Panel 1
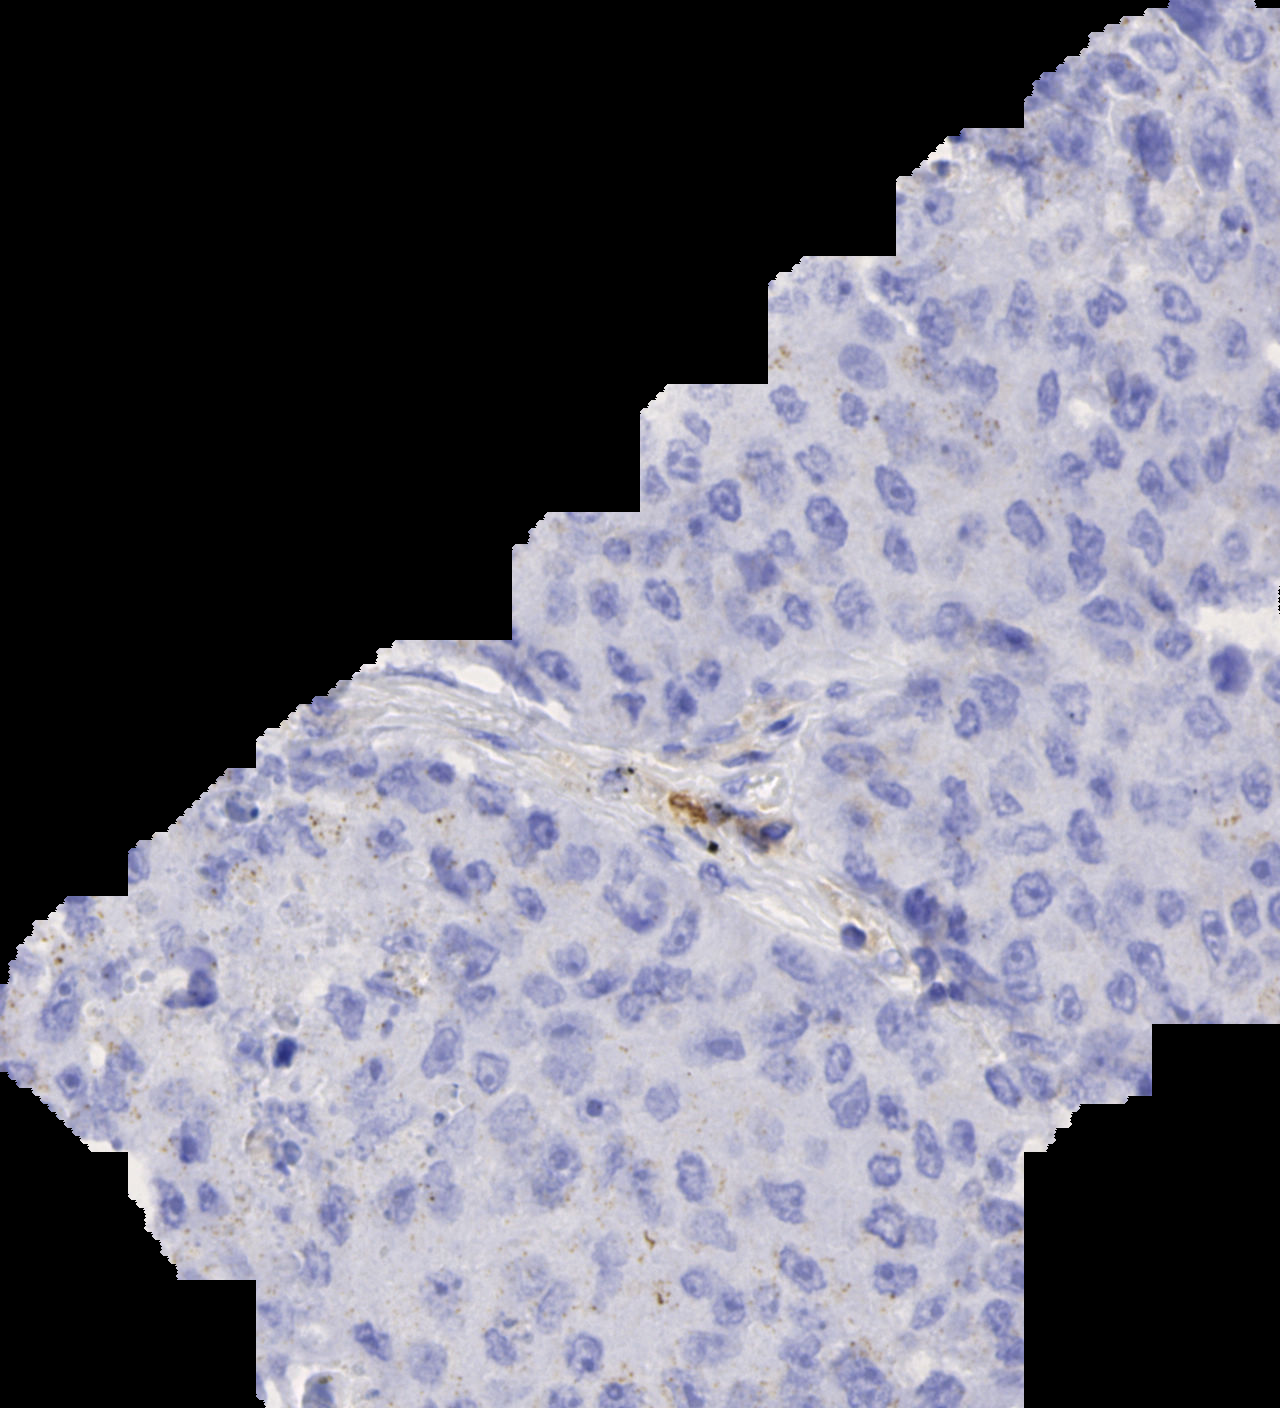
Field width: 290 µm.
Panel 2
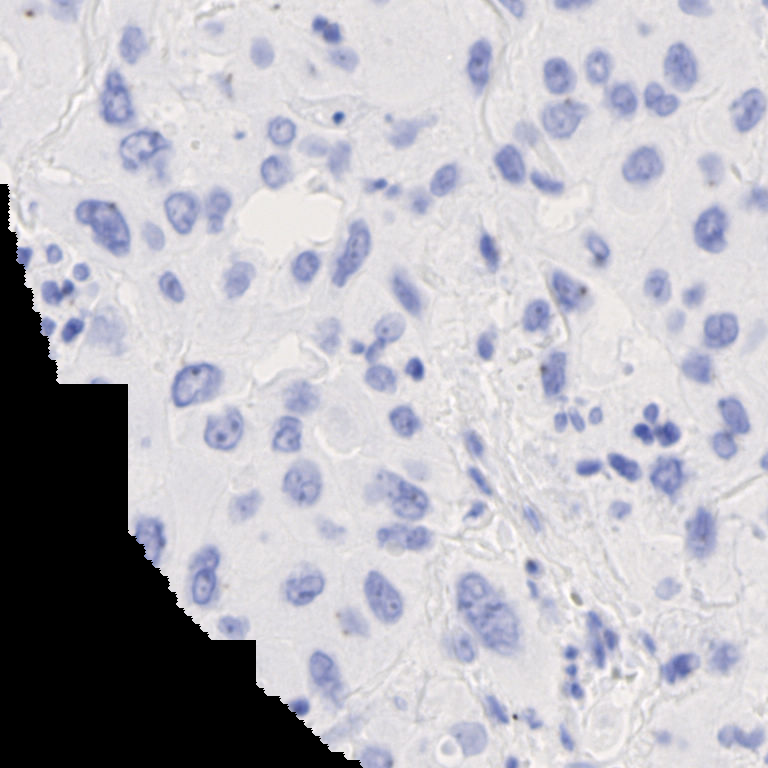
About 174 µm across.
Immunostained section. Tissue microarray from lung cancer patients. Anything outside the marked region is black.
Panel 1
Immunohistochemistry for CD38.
Tumor tissue.
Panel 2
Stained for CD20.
The region was marked as tumor tissue.